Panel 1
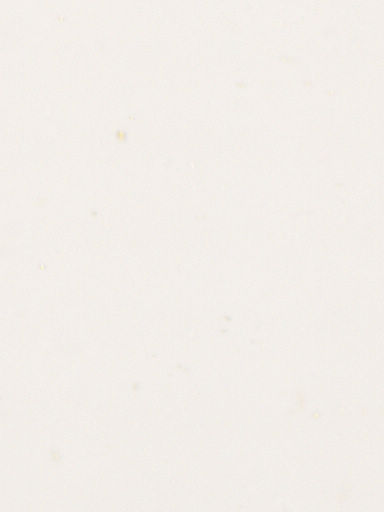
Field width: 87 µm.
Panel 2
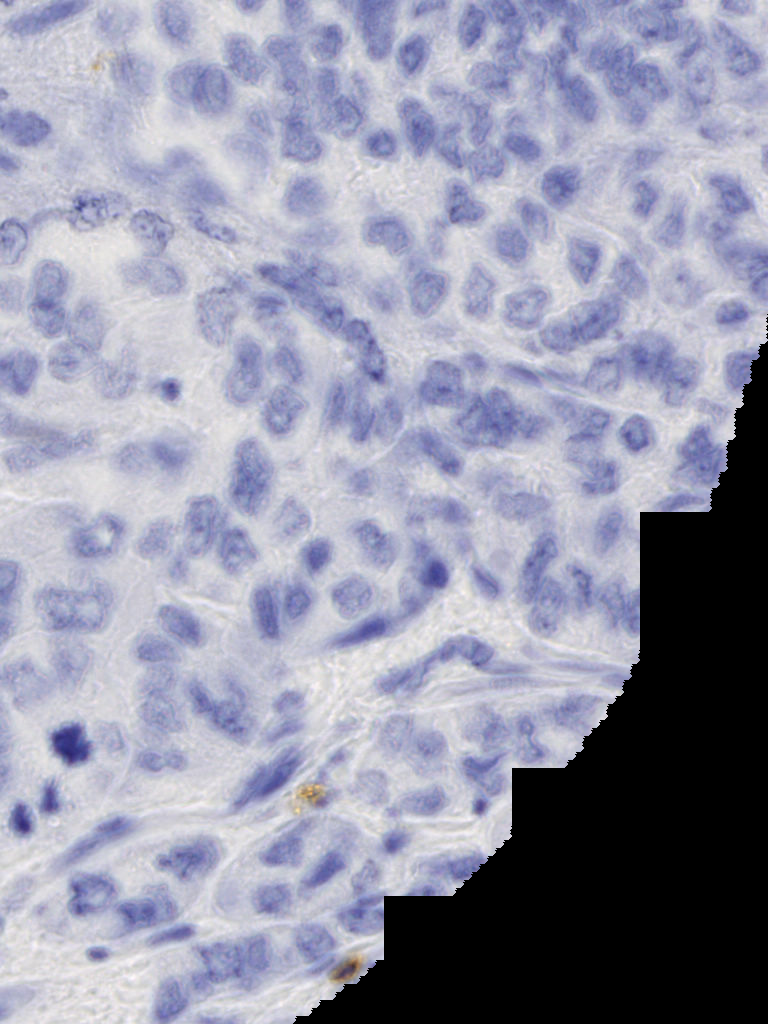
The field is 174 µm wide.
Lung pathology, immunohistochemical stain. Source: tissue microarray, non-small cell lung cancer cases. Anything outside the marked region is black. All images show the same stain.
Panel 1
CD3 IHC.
Labeled "background".
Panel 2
The region was marked as tumor.